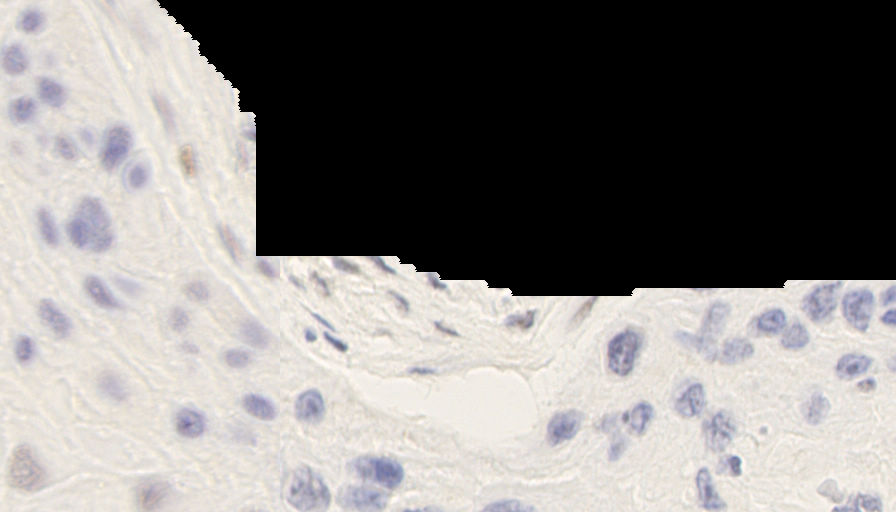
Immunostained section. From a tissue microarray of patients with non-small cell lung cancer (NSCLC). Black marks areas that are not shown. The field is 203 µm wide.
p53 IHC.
The field consists mainly of tumor.